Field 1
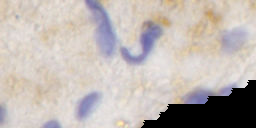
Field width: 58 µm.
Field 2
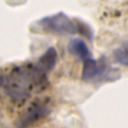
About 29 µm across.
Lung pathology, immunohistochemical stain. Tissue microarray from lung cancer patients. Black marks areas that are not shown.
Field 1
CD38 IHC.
{"tissue": "necrosis"}
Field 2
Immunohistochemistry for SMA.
{"tissue": "alveoli"}